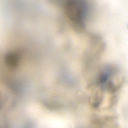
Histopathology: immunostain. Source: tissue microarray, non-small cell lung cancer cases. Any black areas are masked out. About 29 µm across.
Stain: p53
Tissue: alveoli